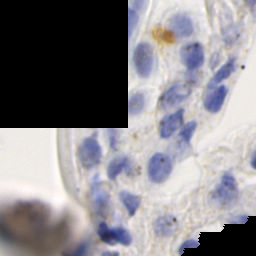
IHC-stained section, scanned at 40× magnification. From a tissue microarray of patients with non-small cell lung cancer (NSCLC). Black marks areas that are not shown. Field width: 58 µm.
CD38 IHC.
Predominantly alveolar tissue.